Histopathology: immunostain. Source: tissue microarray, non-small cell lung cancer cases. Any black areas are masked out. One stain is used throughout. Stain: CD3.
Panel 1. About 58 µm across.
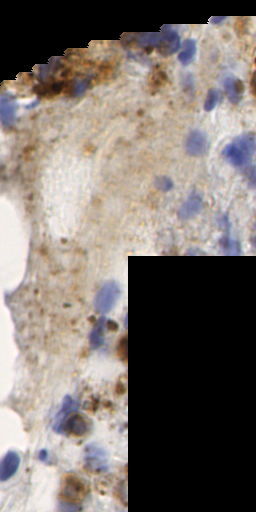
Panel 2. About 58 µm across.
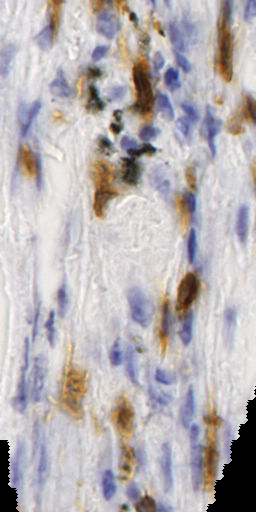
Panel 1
This field shows alveolar tissue.
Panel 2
Stroma.